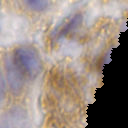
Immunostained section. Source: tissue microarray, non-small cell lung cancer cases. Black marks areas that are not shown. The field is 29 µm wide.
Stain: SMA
Tissue: stroma